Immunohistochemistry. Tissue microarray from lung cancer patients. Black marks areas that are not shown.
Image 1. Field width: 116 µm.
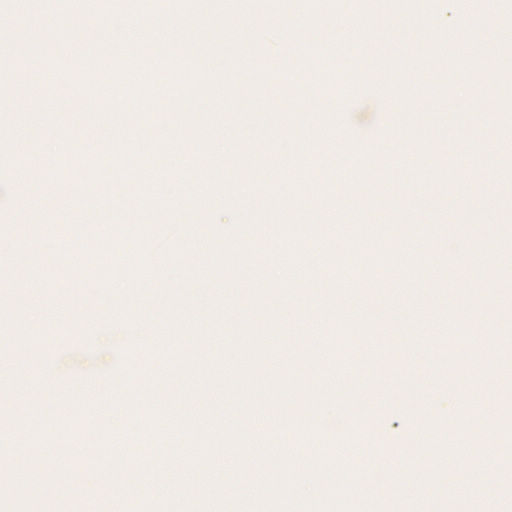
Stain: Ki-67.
Tissue type: background.
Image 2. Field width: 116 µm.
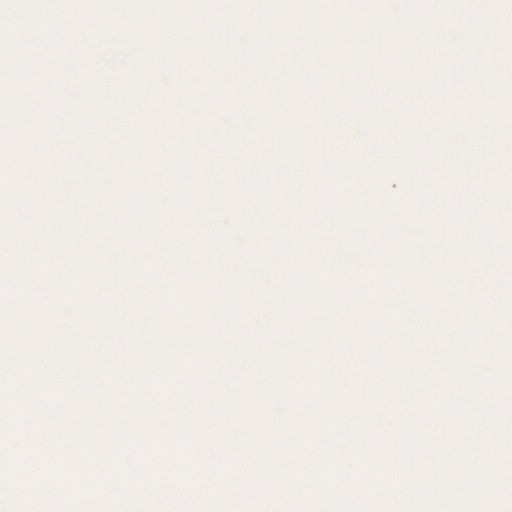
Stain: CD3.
Background.
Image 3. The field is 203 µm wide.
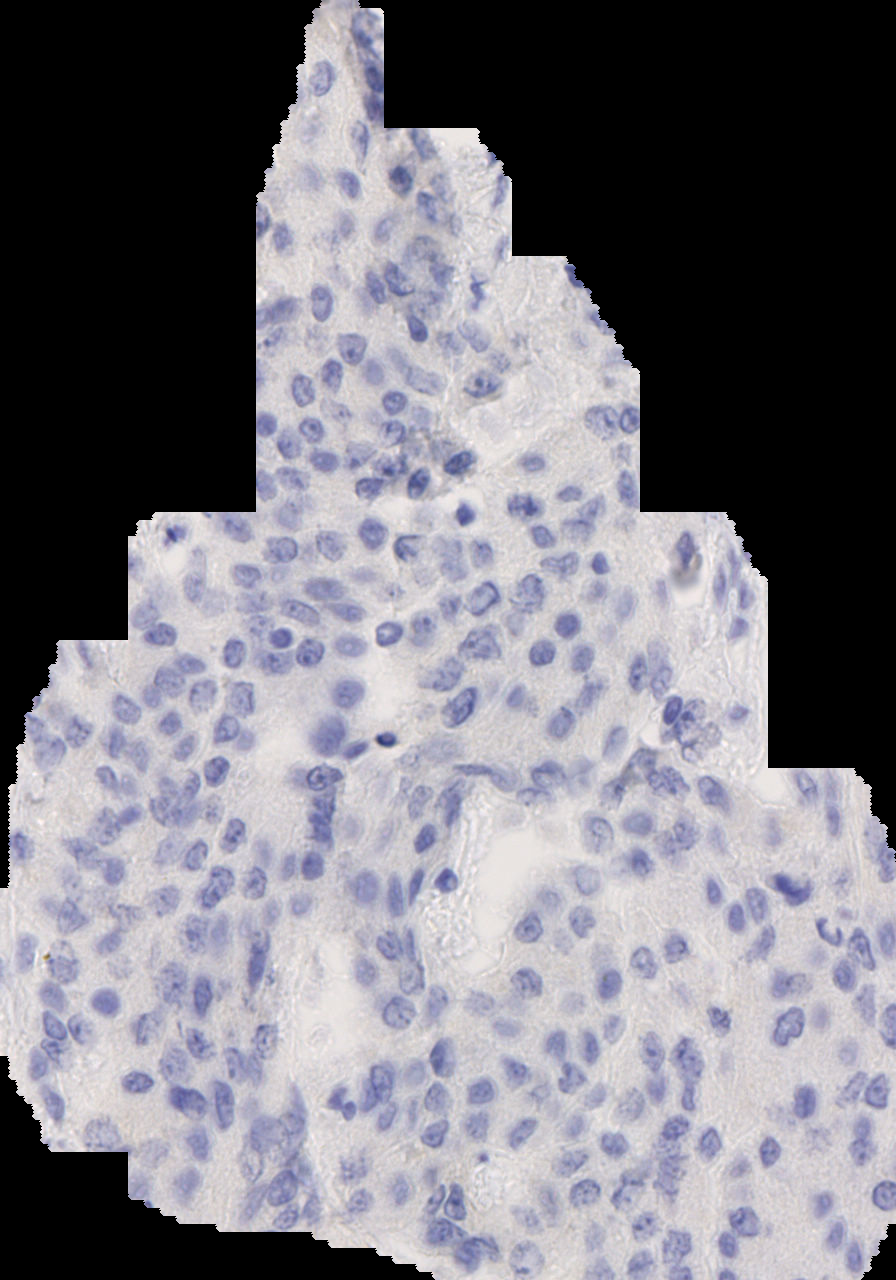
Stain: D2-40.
Predominantly tumor cells.
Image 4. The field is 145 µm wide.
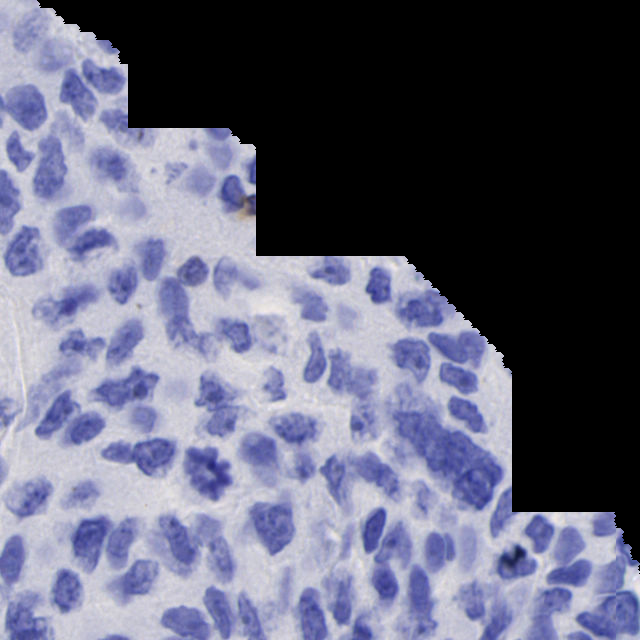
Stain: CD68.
The region was marked as tumor cells.